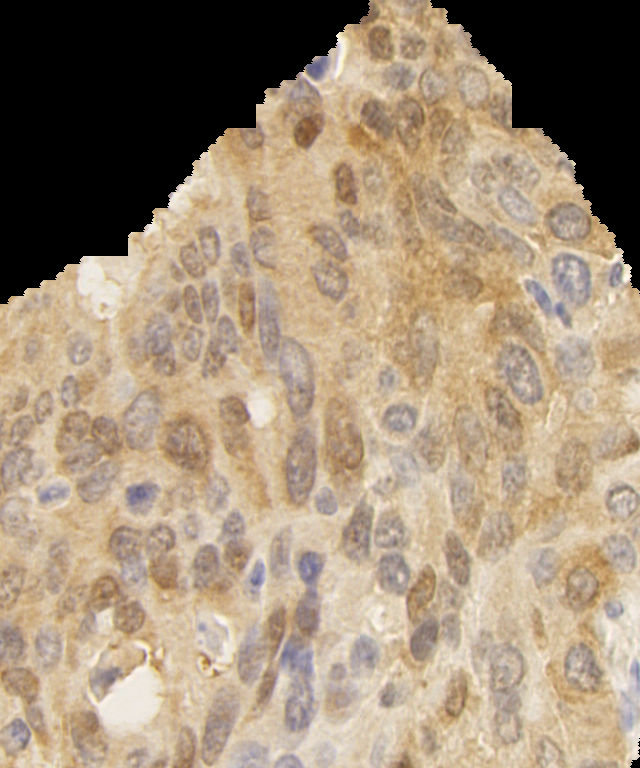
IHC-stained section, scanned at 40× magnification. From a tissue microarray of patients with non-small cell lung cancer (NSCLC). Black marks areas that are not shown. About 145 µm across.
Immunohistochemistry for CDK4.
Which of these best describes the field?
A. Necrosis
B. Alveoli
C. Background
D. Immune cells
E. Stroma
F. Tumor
F. Tumor